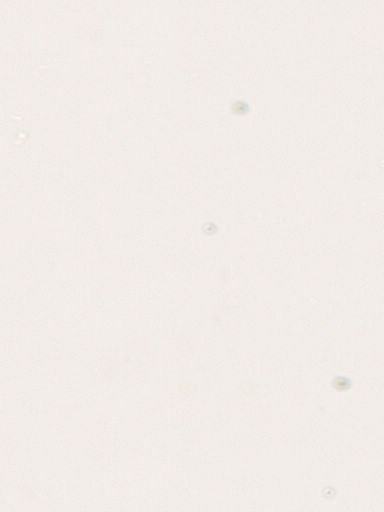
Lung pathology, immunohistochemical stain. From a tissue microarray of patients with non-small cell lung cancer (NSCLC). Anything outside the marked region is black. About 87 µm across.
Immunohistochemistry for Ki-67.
Background.